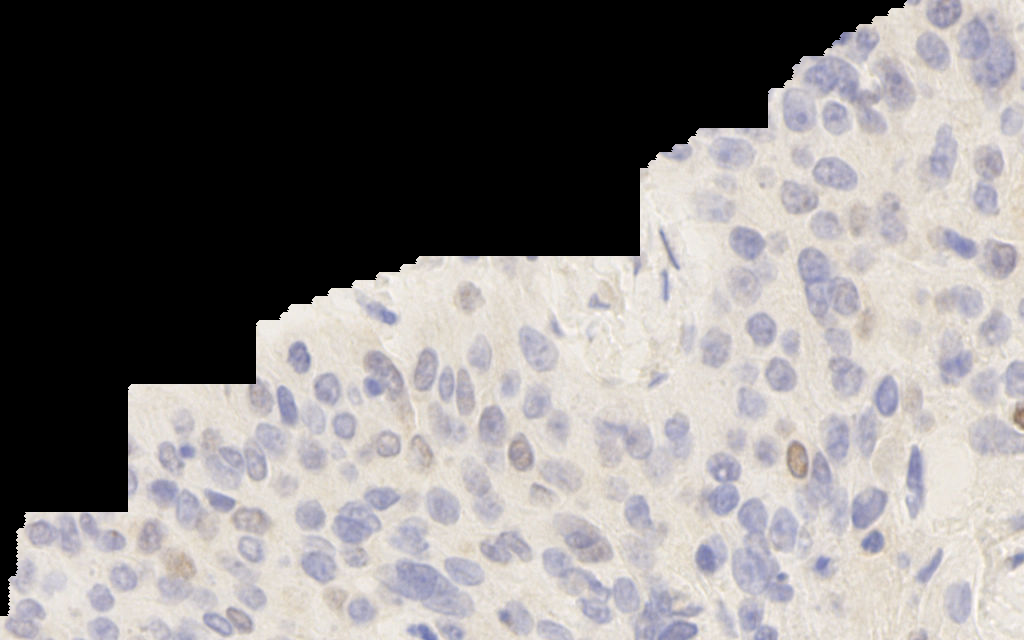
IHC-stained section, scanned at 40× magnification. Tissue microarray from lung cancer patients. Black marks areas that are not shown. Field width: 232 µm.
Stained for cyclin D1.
{"tissue": "tumor"}